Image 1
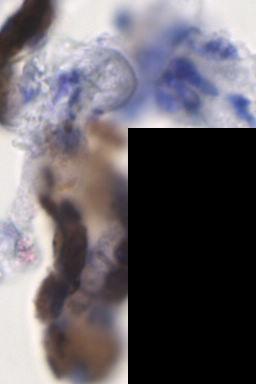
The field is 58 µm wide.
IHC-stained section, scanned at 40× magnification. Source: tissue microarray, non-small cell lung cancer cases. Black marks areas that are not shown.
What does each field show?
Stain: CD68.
Alveolar tissue.
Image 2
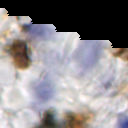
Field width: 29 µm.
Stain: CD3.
Alveolar tissue.